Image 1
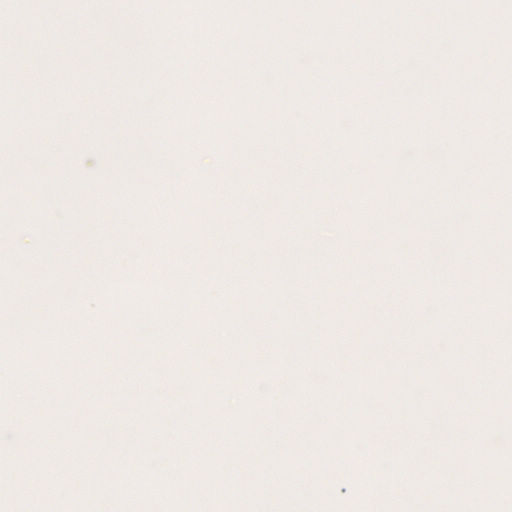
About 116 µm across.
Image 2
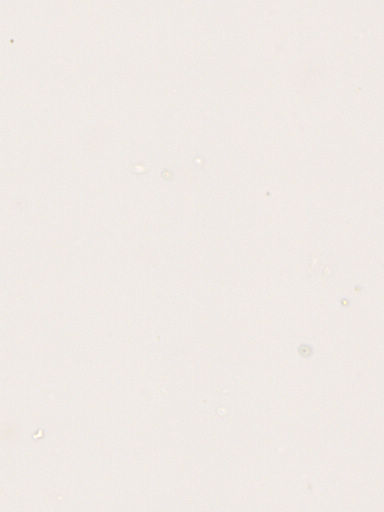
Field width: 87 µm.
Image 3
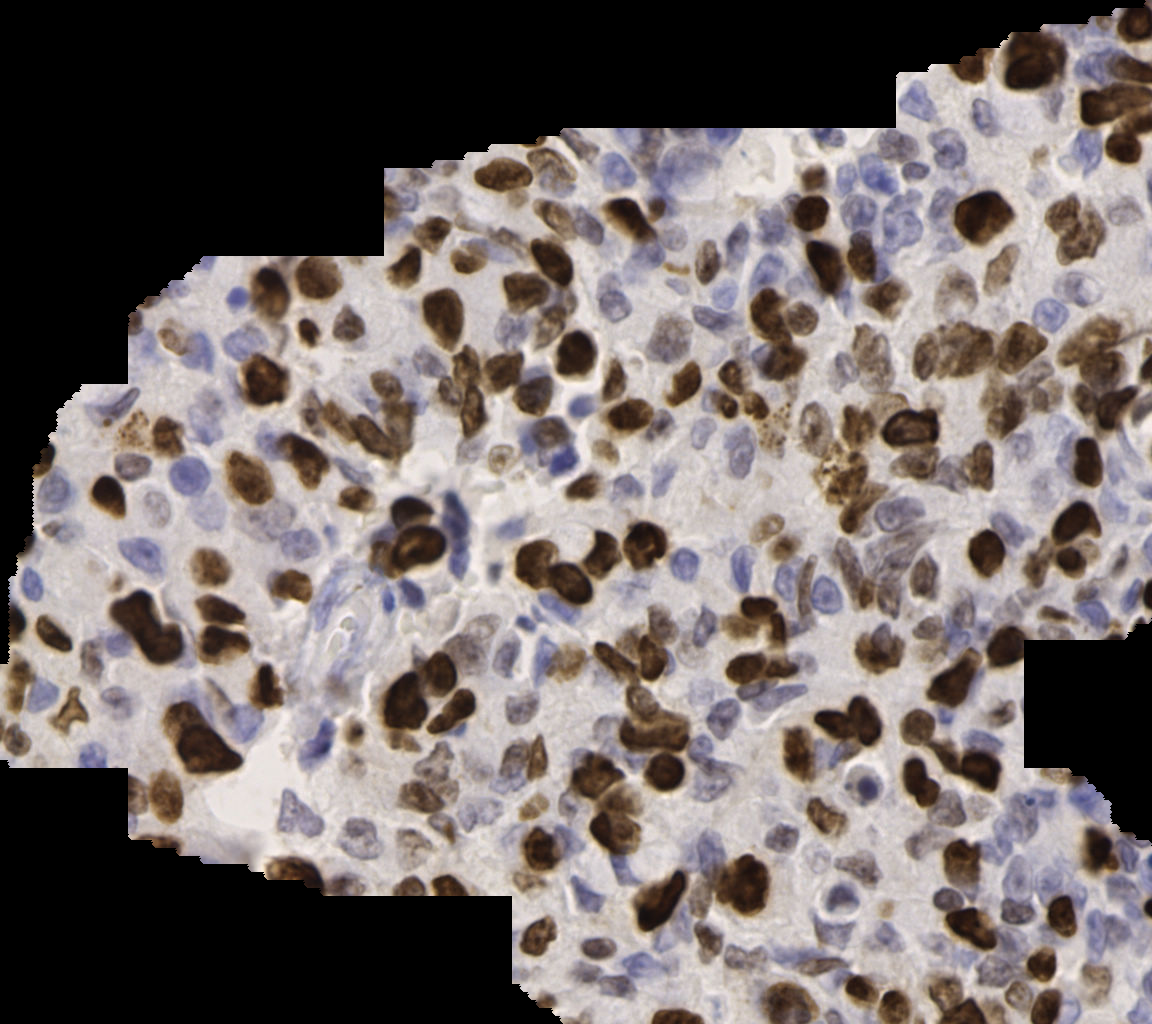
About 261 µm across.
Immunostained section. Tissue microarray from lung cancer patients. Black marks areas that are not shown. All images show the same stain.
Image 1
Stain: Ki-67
Tissue: background
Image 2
Tissue: background
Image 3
Tissue: tumor